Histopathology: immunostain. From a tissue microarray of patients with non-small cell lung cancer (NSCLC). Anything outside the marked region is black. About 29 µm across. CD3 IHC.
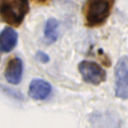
{"tissue": "alveoli"}